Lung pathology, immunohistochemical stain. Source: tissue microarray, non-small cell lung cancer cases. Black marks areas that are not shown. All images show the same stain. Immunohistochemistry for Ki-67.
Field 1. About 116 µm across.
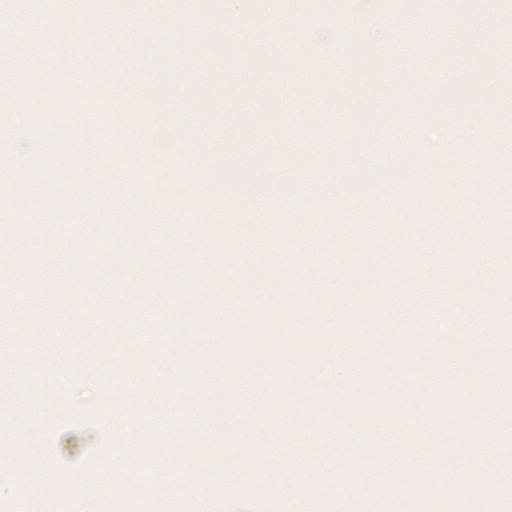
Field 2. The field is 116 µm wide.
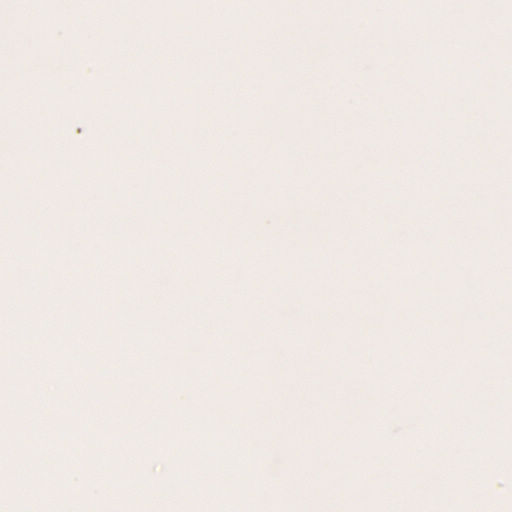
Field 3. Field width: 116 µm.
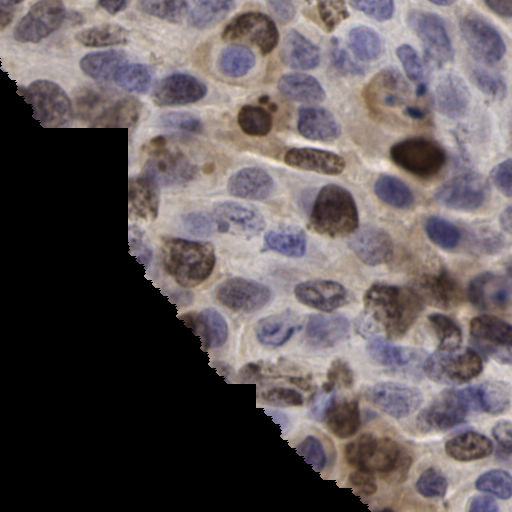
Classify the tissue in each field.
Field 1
Background.
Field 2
Background.
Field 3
Tumor cells.